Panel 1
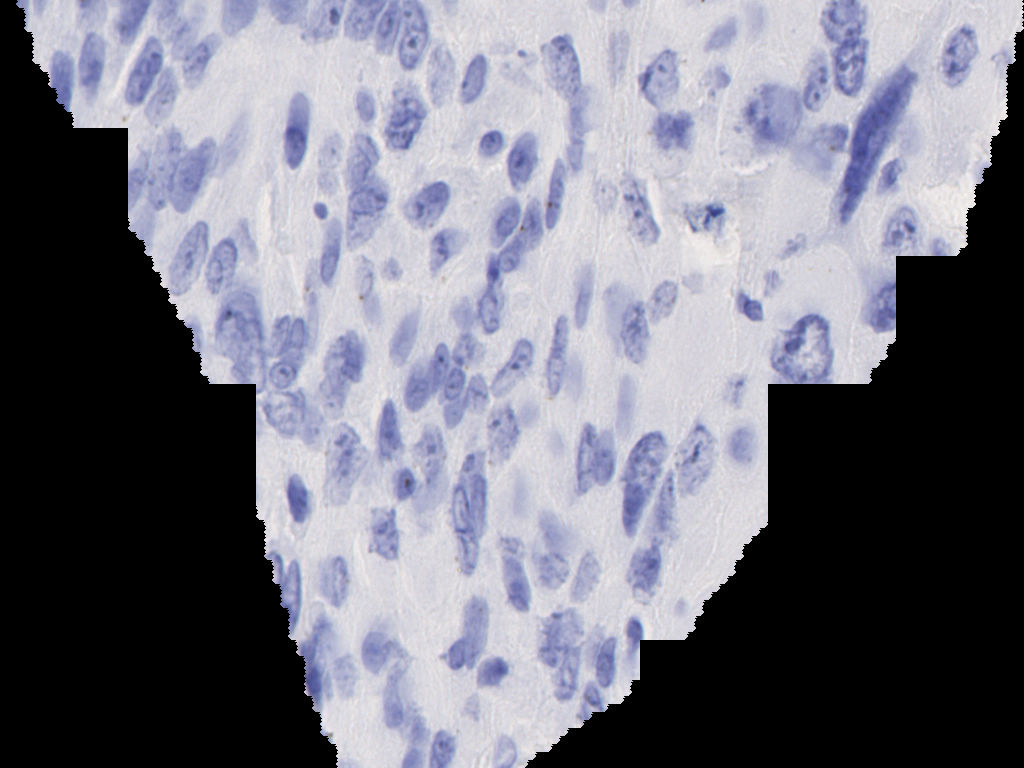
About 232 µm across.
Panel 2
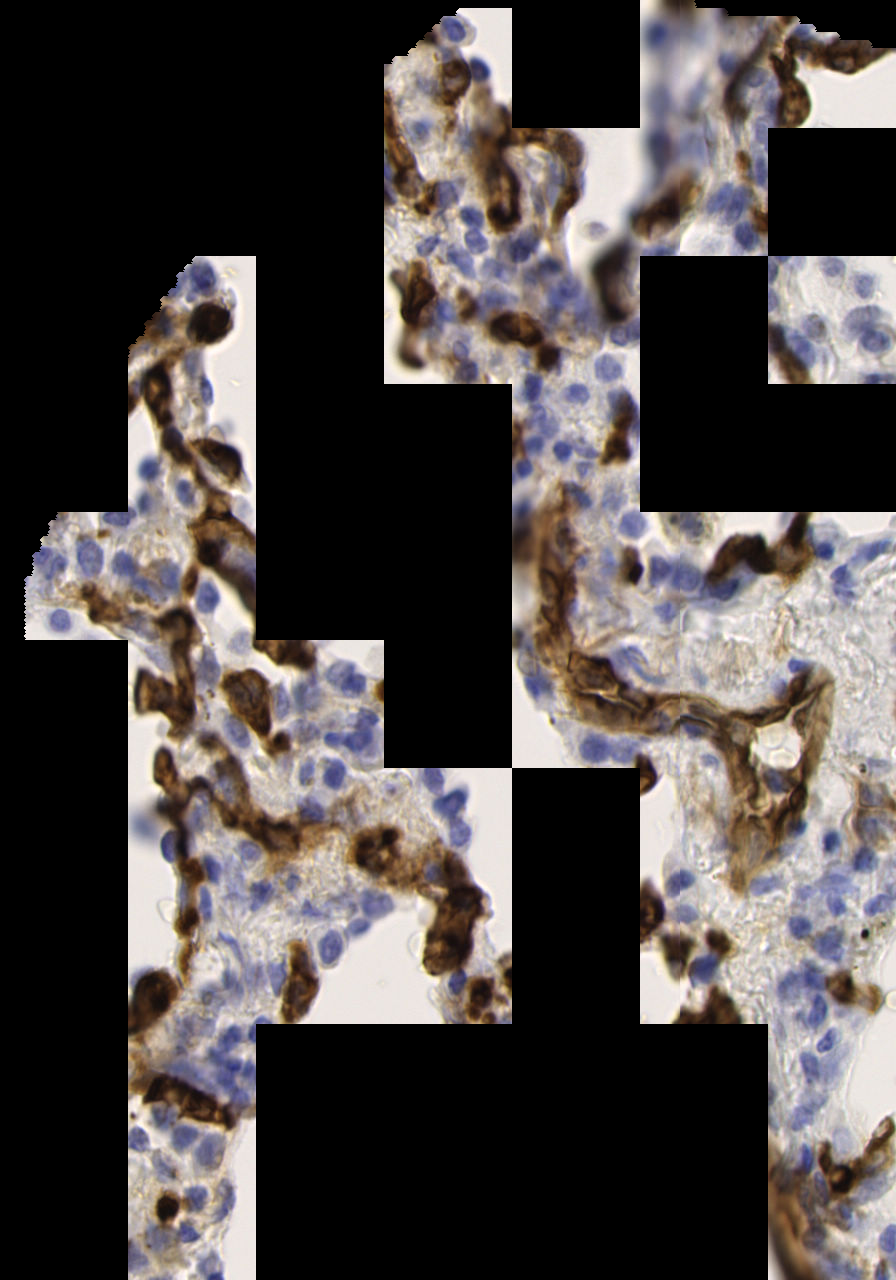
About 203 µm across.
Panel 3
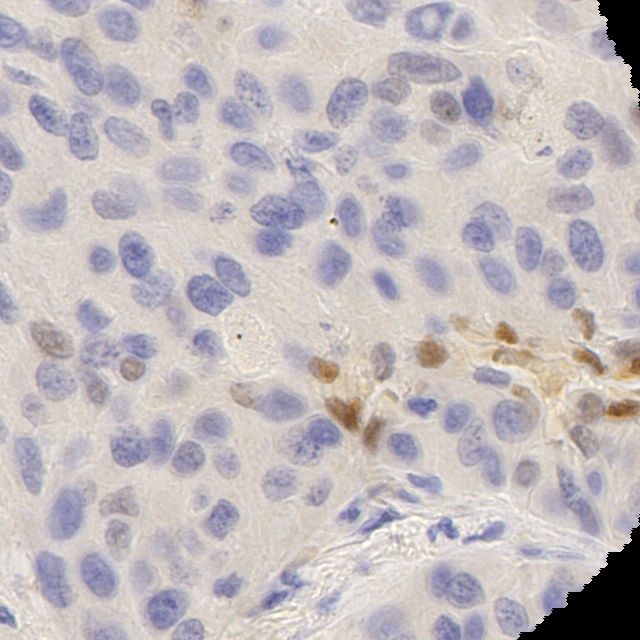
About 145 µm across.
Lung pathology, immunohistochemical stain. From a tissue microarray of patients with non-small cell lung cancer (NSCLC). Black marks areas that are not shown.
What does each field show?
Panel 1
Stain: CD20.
Tumor cells.
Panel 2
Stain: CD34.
Alveolar tissue.
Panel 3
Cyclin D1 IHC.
Tumor cells.